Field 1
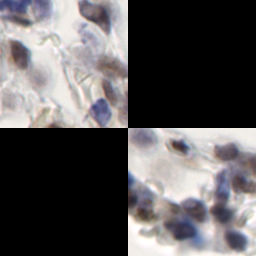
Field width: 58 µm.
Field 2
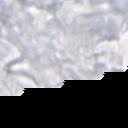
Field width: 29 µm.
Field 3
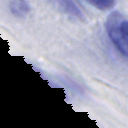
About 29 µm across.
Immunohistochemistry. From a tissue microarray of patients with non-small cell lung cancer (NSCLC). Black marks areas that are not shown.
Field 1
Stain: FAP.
The field consists mainly of alveolar tissue.
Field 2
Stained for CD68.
Alveolar tissue.
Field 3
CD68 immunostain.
This field shows tumor.